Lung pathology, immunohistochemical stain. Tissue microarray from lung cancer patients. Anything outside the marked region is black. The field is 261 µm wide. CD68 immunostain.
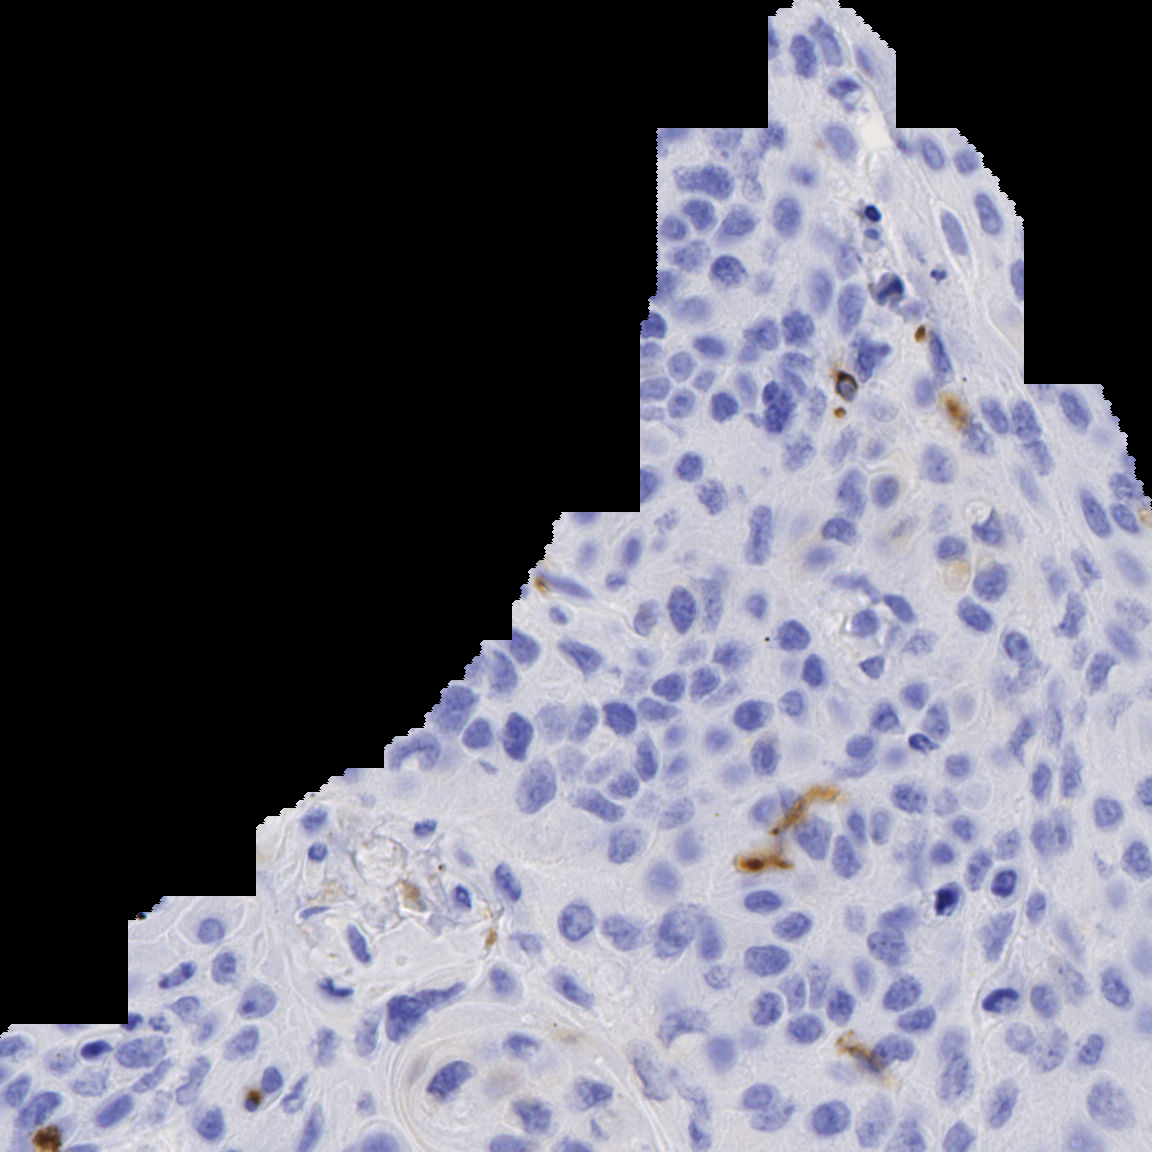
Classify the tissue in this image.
Tumor cells.